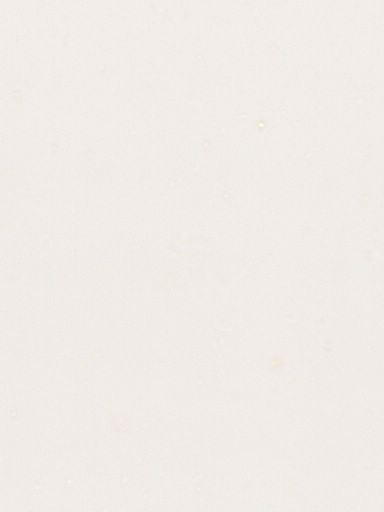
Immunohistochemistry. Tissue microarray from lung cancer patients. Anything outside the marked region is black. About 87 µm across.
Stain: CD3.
Labeled "background".